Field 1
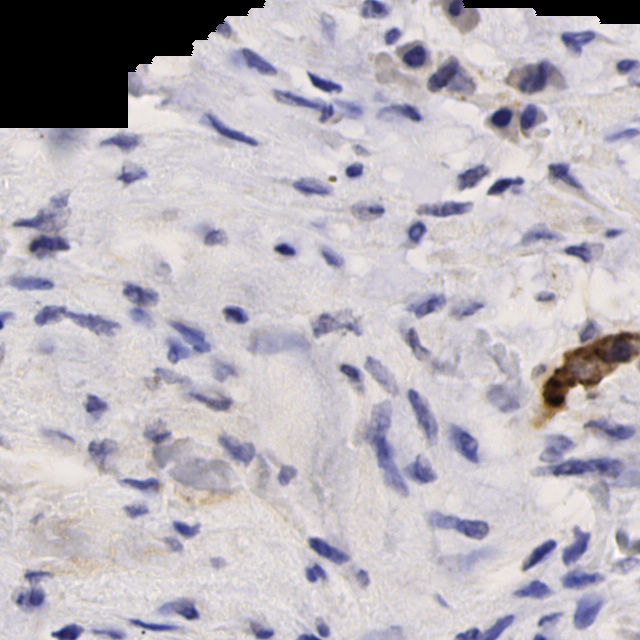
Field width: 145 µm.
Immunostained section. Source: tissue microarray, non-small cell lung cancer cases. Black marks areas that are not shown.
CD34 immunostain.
Tissue type: stroma.
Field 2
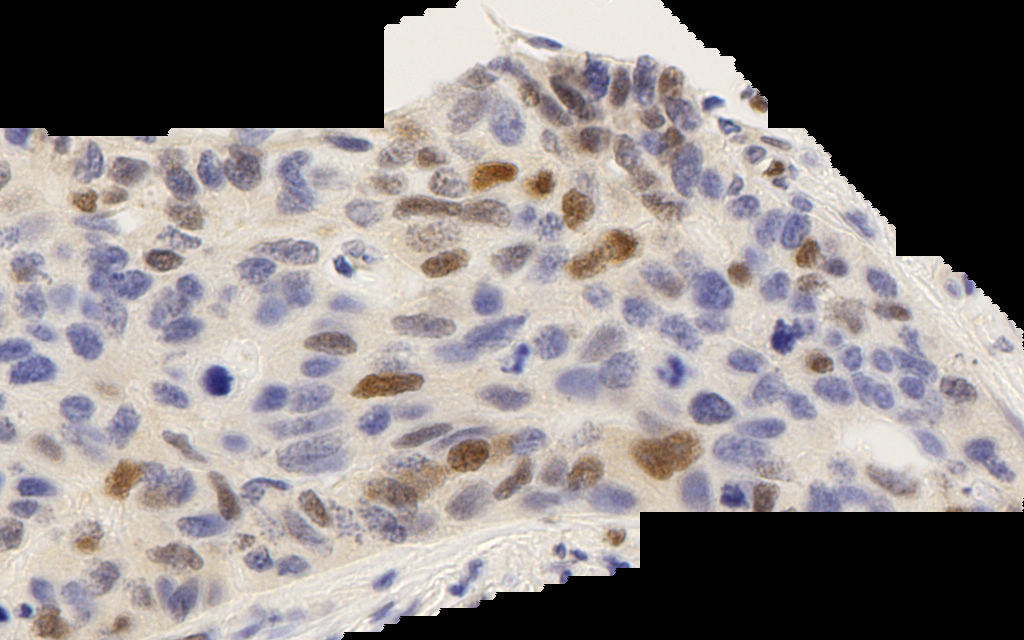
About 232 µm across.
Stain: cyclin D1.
The region was marked as tumor tissue.